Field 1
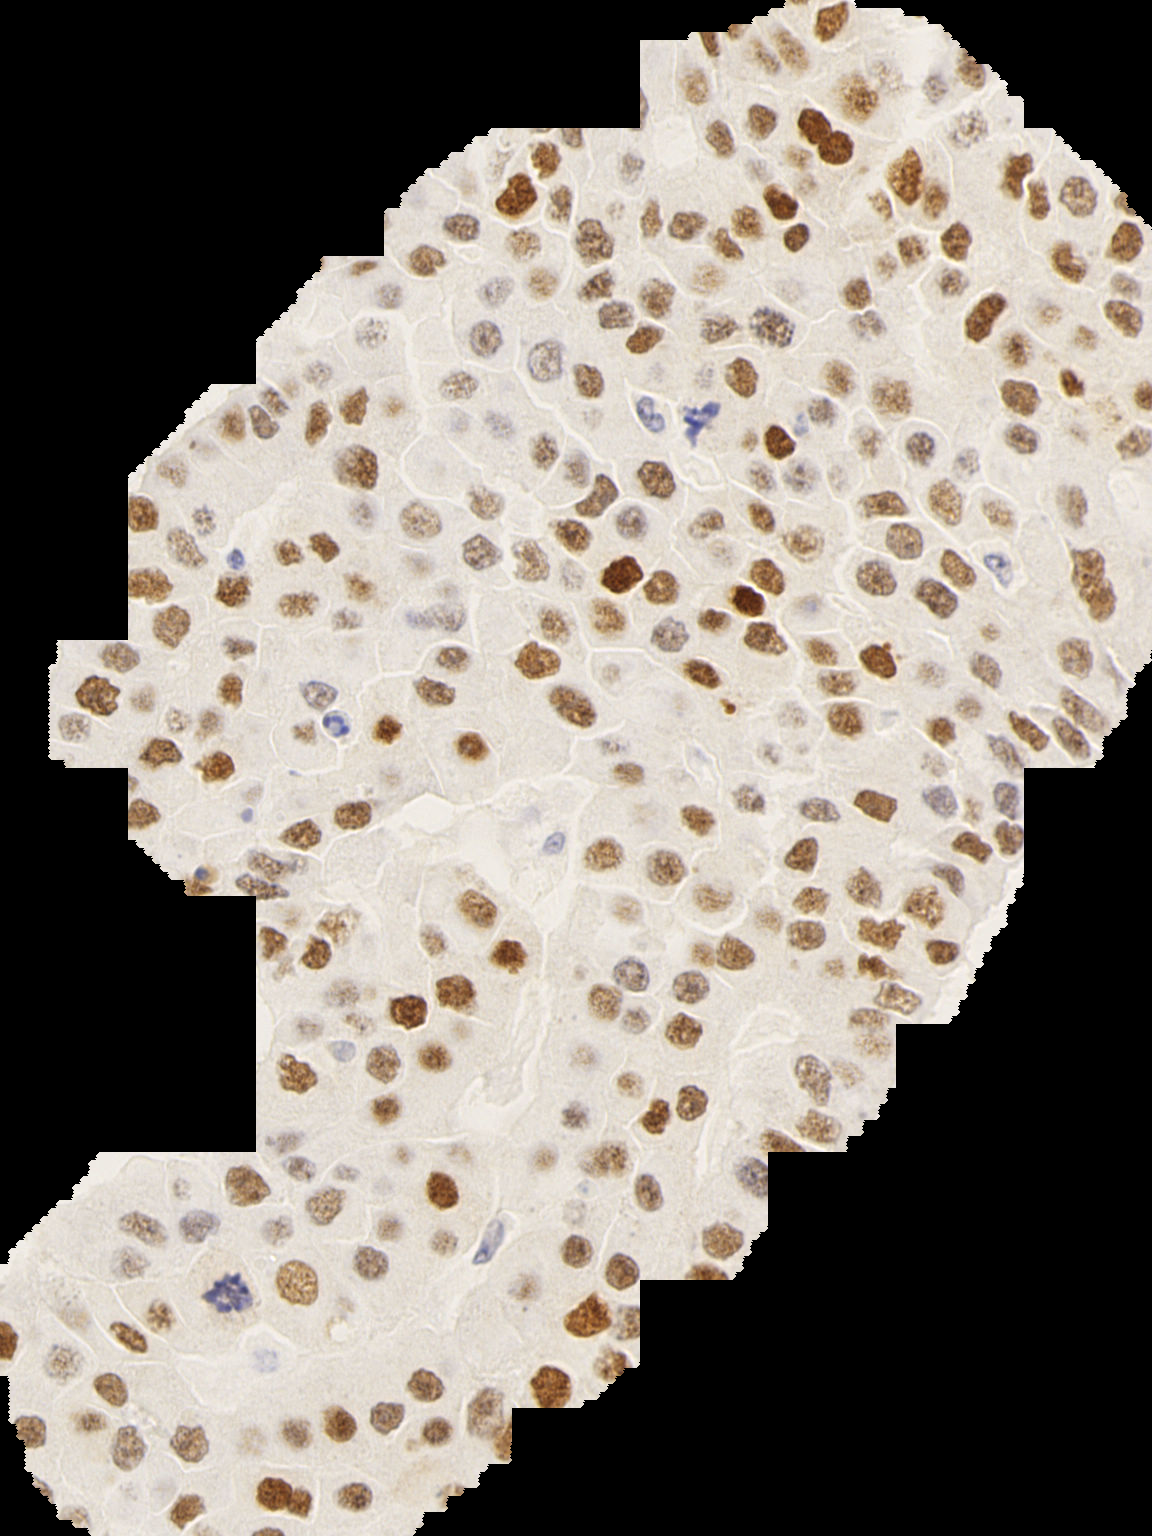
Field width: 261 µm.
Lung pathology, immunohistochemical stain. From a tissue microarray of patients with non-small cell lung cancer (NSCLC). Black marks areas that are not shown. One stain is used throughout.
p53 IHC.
The field consists mainly of tumor.
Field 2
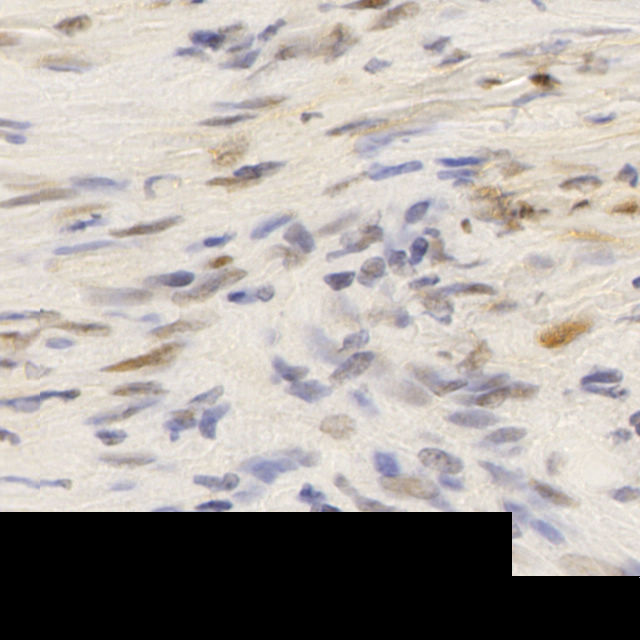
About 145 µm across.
Stroma.
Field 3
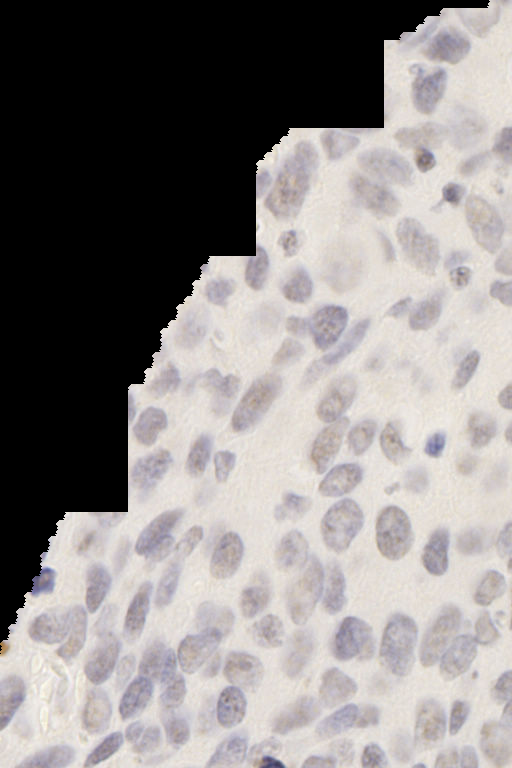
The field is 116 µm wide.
The region was marked as tumor.